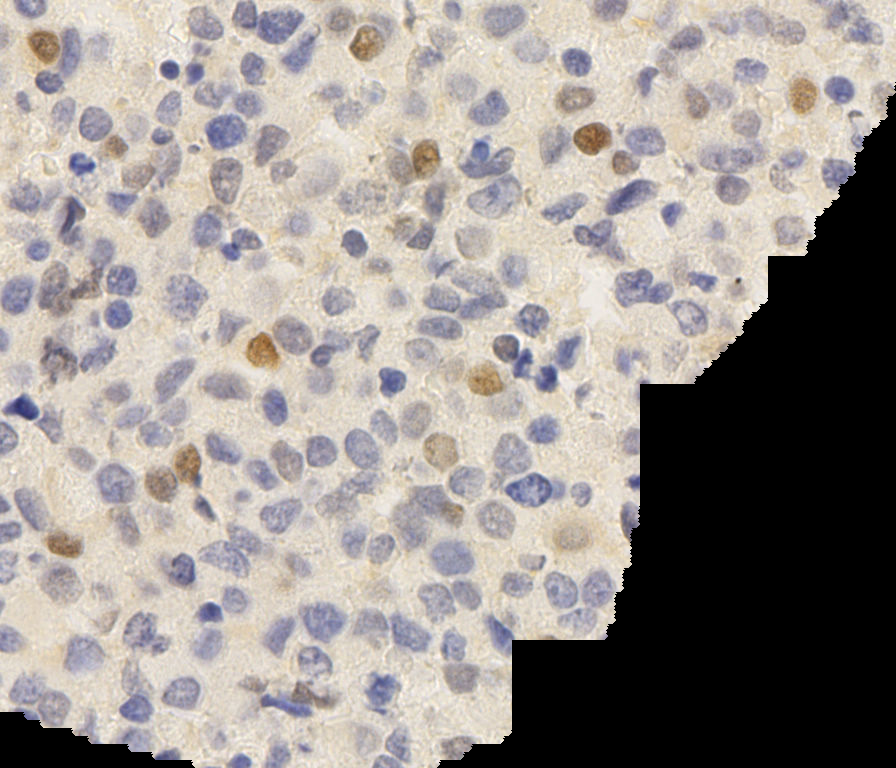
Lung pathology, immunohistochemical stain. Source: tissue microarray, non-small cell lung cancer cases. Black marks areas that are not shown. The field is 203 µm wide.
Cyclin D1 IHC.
Predominantly tumor tissue.